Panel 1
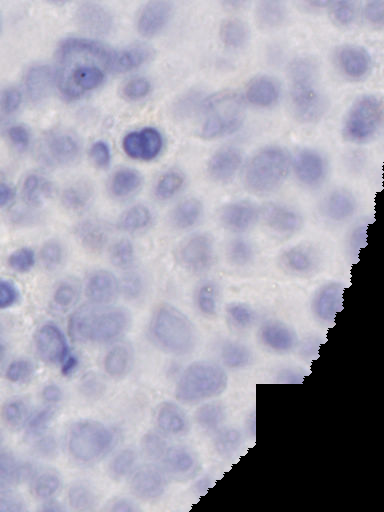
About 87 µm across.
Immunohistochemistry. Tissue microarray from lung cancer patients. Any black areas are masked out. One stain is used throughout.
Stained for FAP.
The region was marked as tumor.
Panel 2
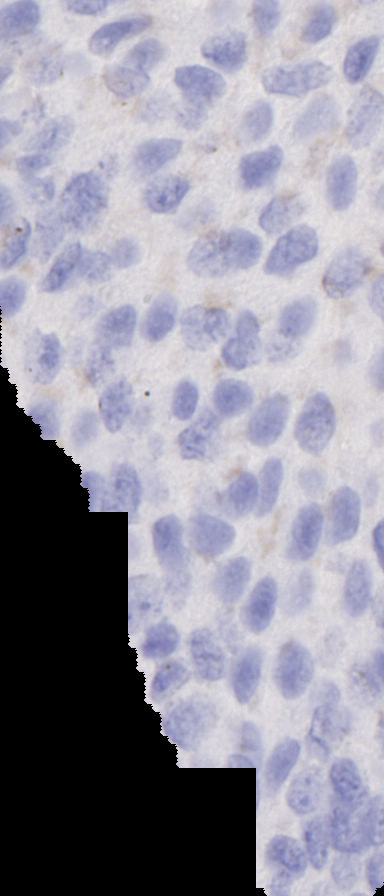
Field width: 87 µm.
The field consists mainly of tumor.
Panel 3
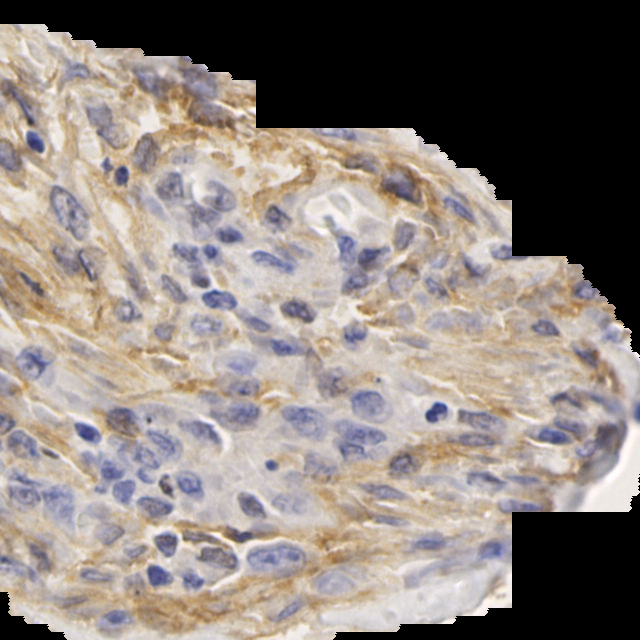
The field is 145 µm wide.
The field consists mainly of stromal tissue.